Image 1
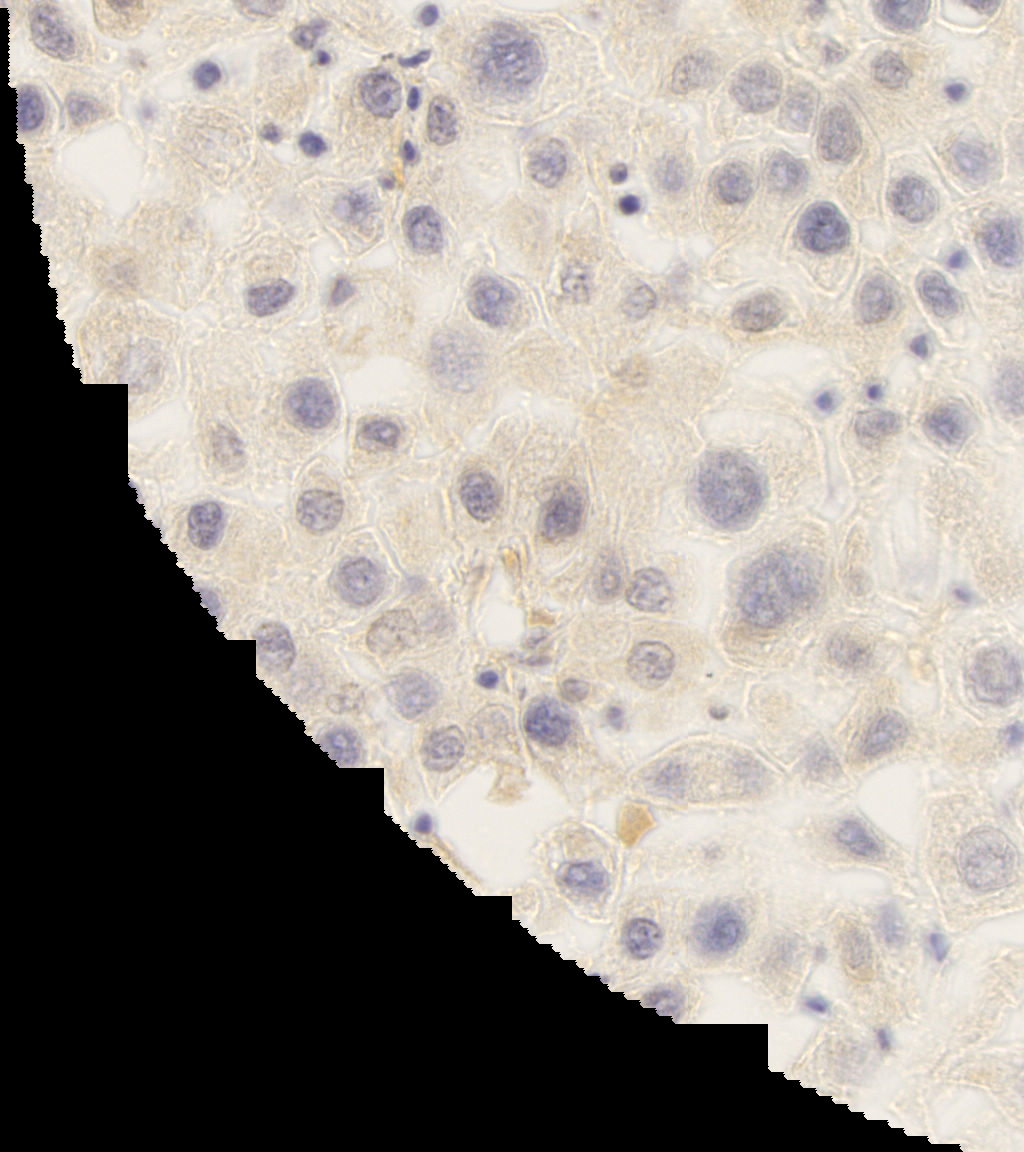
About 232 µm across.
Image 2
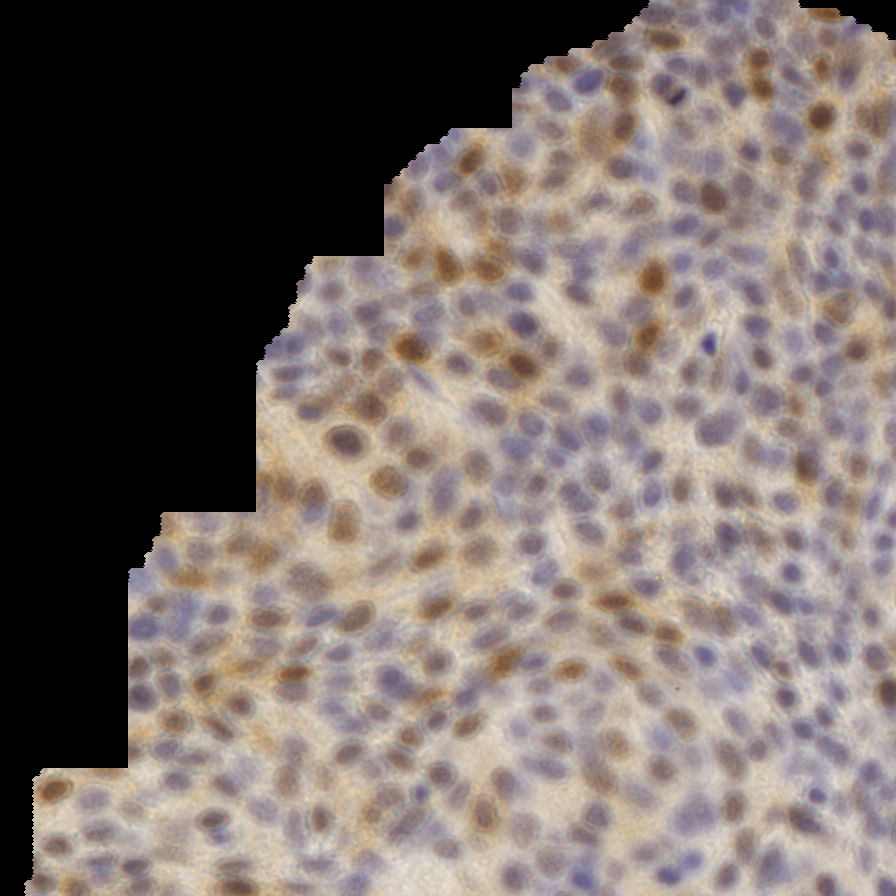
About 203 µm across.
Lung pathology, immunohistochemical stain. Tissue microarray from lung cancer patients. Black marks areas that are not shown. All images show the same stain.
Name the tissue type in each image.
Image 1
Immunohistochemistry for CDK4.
Tumor tissue.
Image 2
Tumor tissue.